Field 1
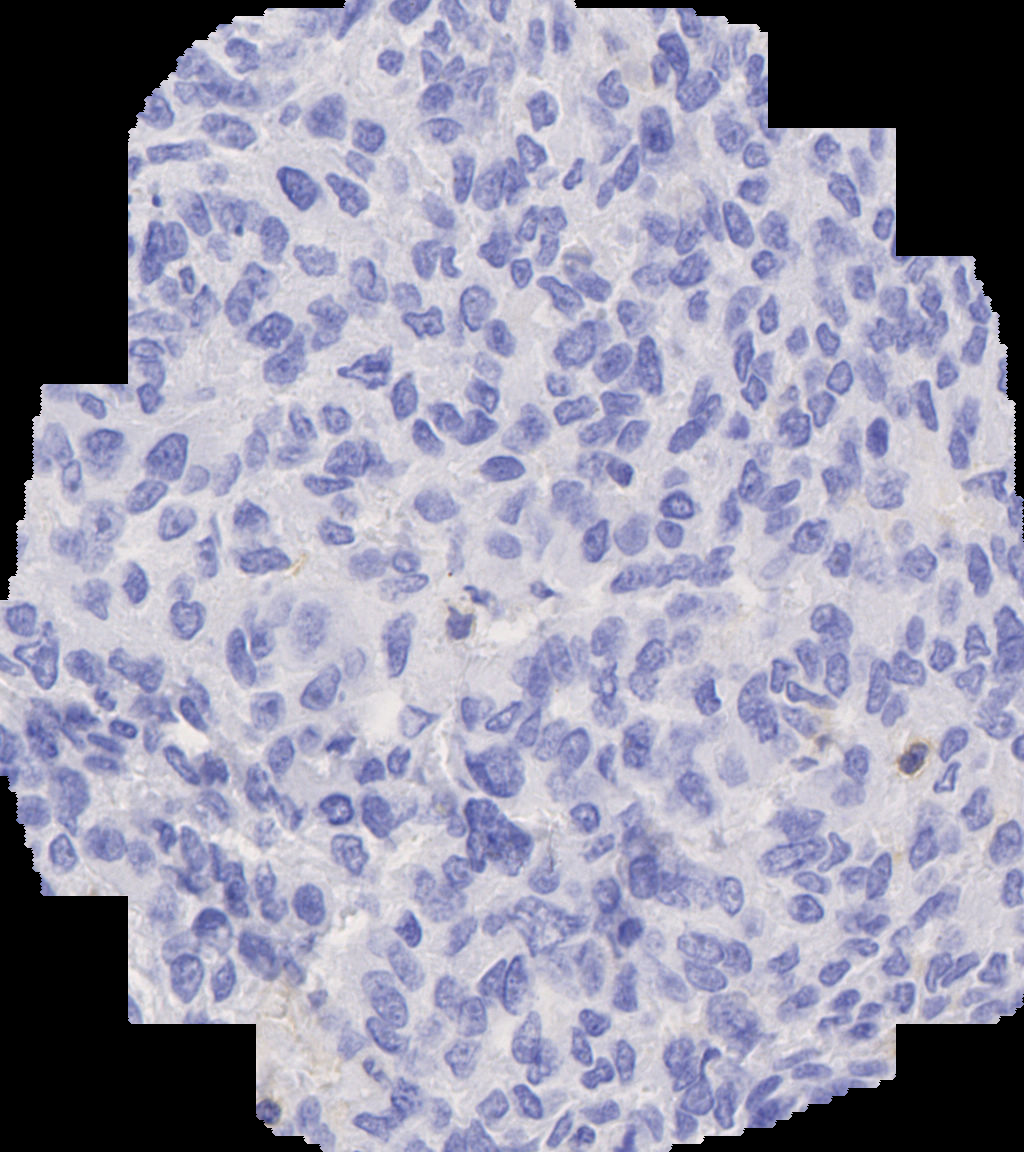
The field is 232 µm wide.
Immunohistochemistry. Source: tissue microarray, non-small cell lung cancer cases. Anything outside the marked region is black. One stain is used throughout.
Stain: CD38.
Tumor cells.
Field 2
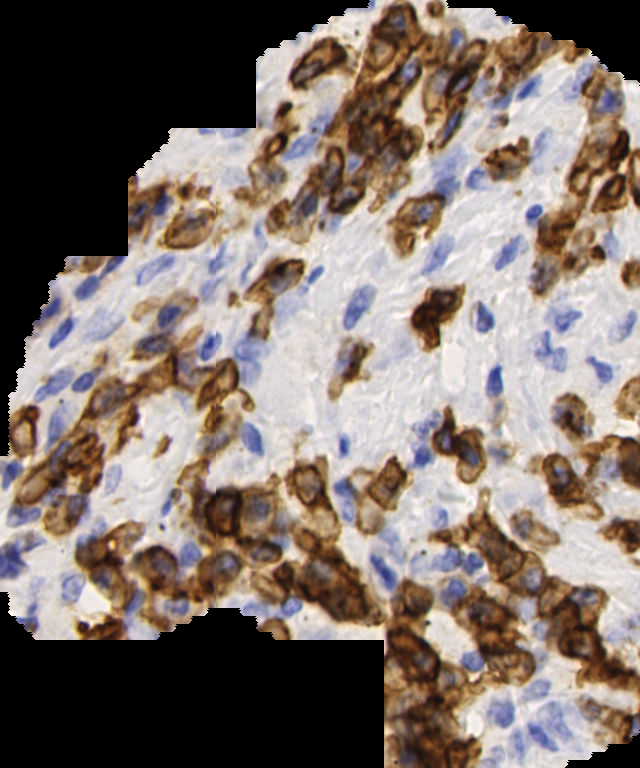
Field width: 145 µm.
Tissue type: immune cells.
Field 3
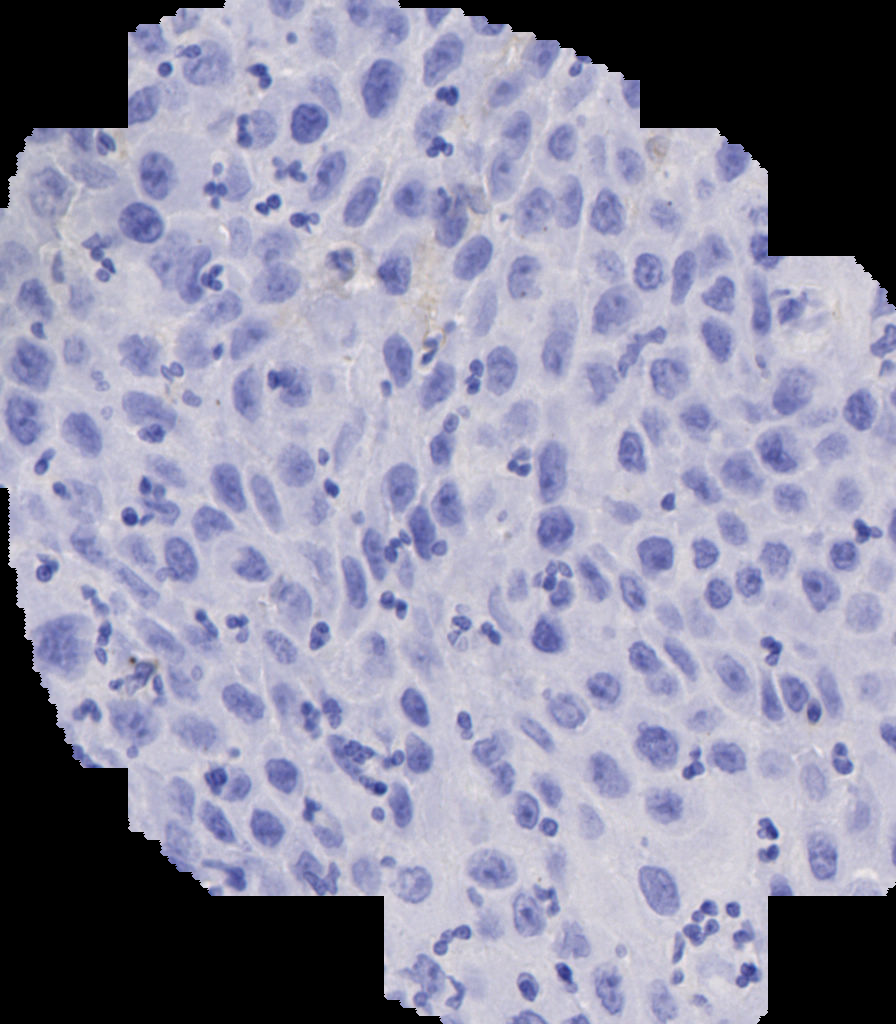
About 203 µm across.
Predominantly tumor cells.